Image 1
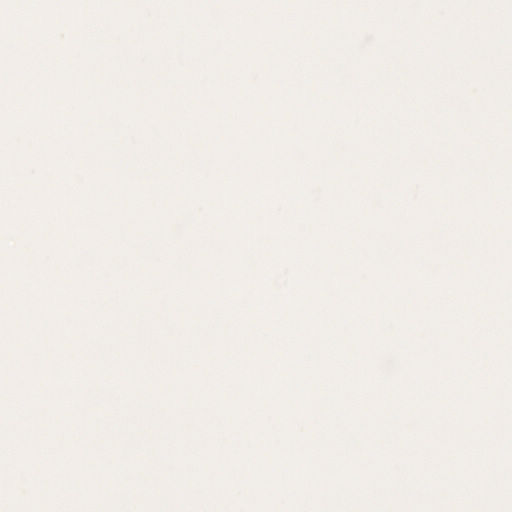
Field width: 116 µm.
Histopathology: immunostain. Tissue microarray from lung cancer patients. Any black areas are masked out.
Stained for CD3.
{"tissue": "background"}
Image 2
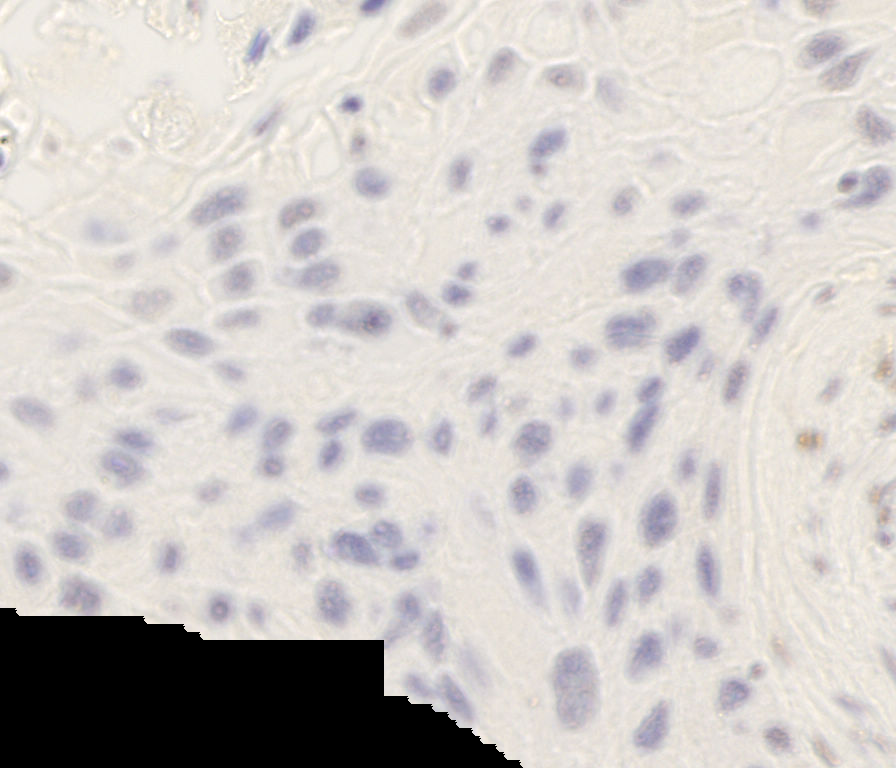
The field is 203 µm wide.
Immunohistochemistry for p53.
{"tissue": "tumor"}
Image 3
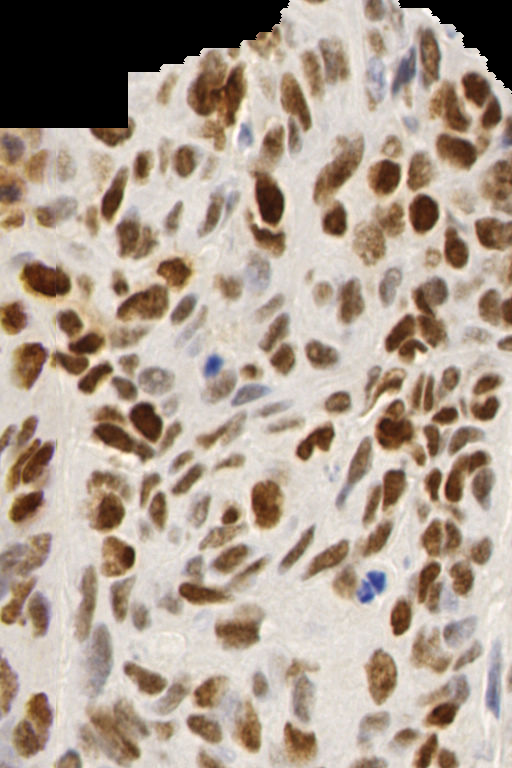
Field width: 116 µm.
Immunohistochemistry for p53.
{"tissue": "tumor"}
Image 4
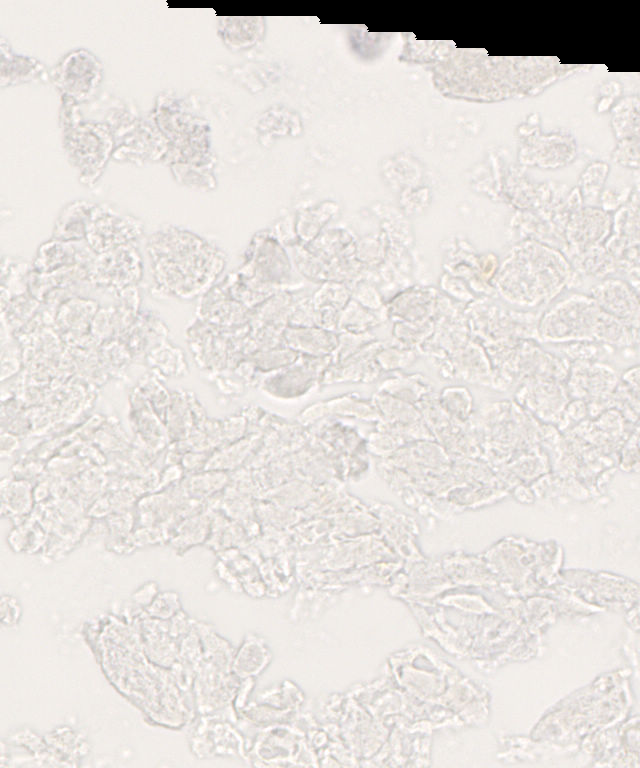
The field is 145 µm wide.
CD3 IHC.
{"tissue": "necrosis"}
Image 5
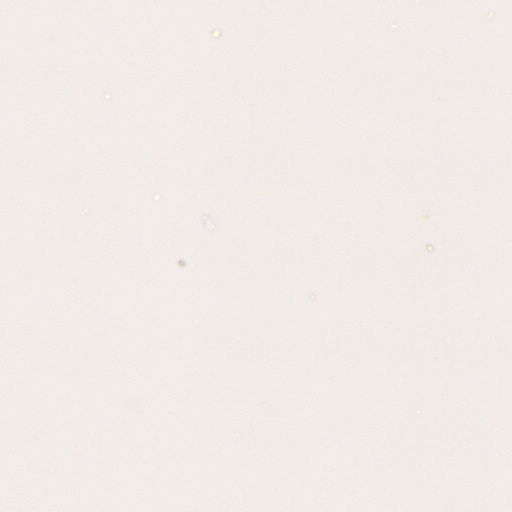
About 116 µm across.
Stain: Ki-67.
{"tissue": "background"}
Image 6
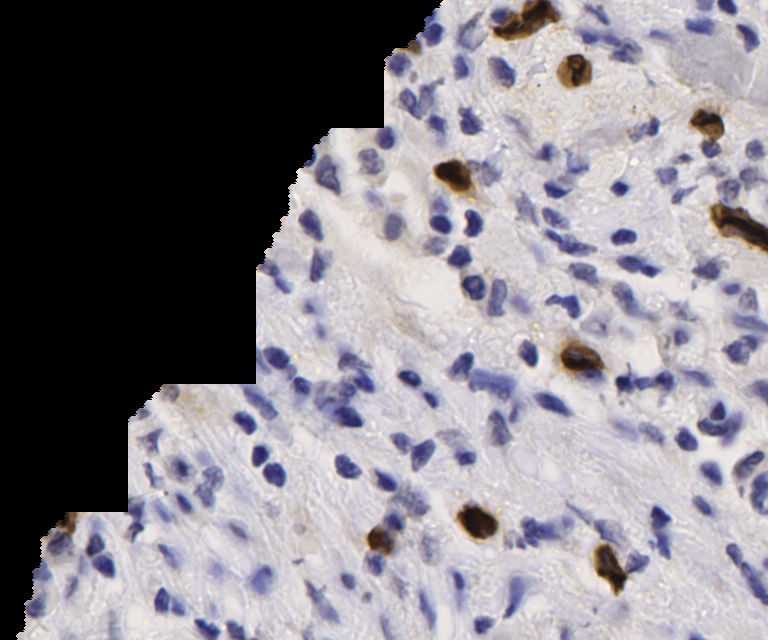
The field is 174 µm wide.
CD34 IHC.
{"tissue": "stroma"}